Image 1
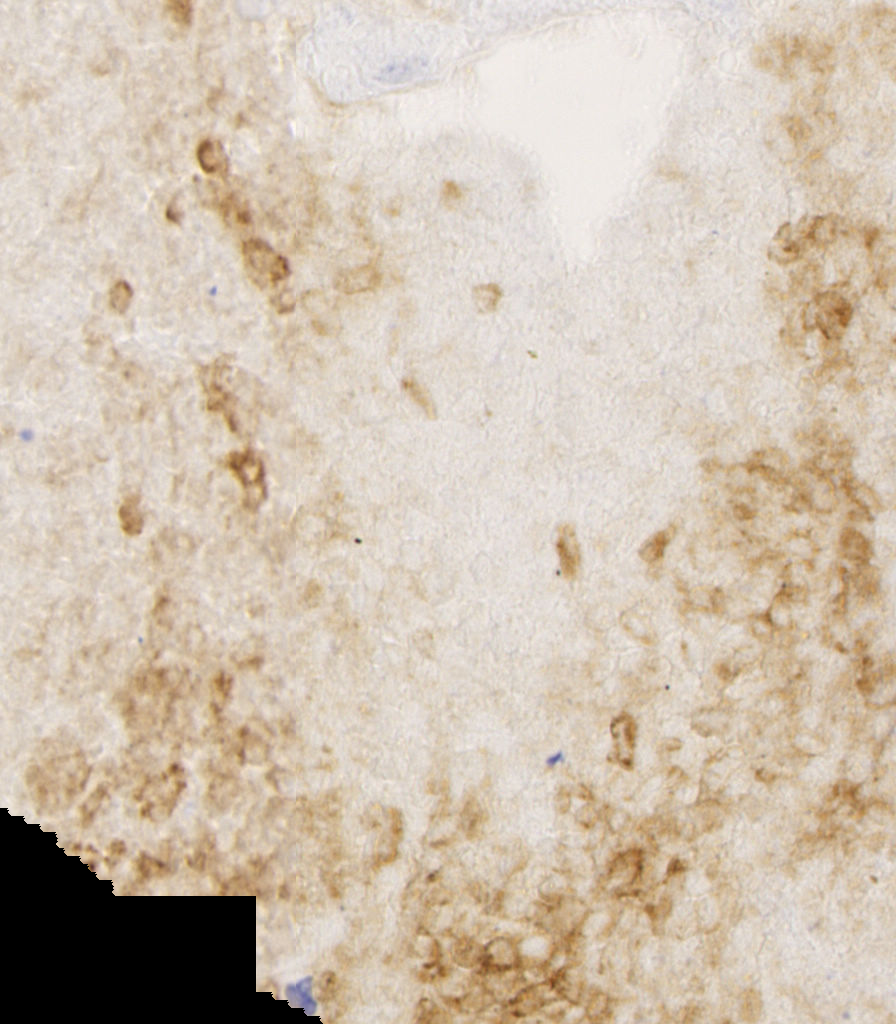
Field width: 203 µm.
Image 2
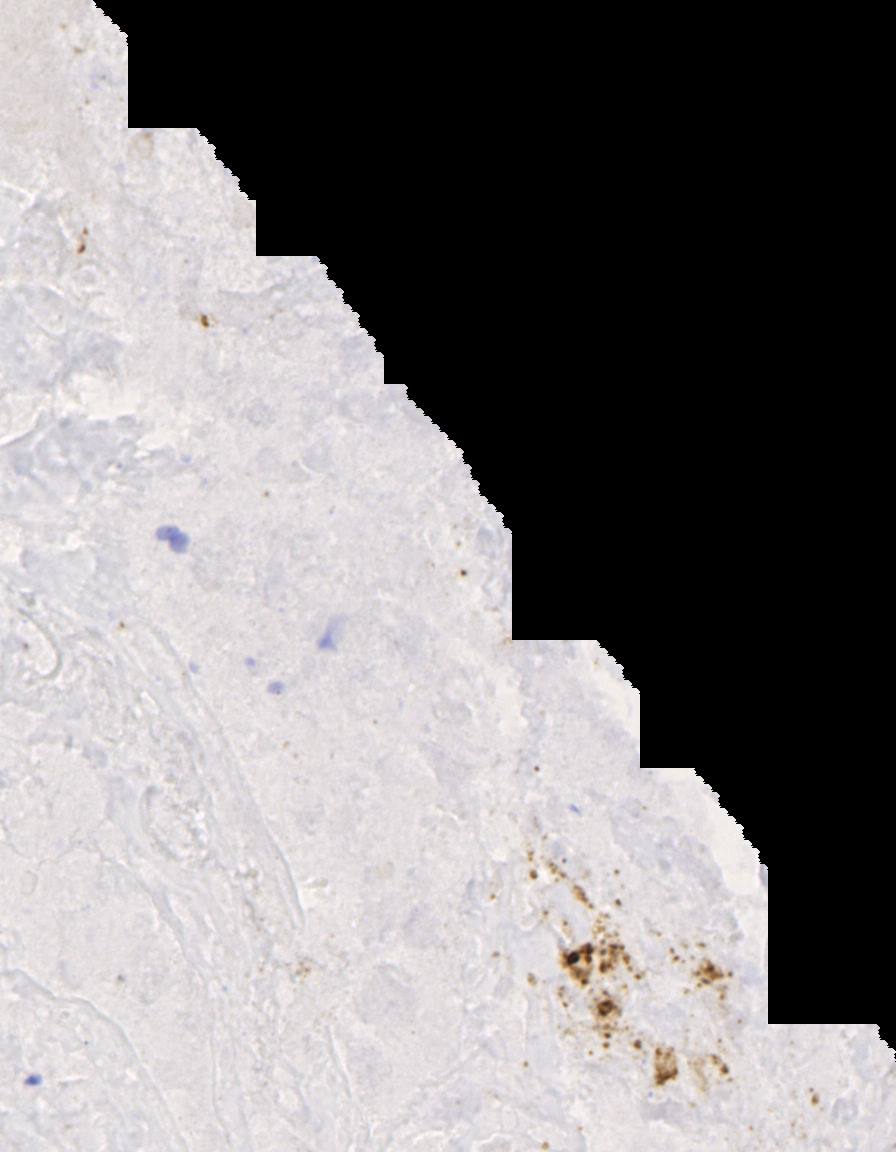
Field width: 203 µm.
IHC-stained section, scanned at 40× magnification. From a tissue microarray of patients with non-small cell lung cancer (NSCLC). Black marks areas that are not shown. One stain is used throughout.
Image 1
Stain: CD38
Tissue: necrosis
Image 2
Tissue: necrosis